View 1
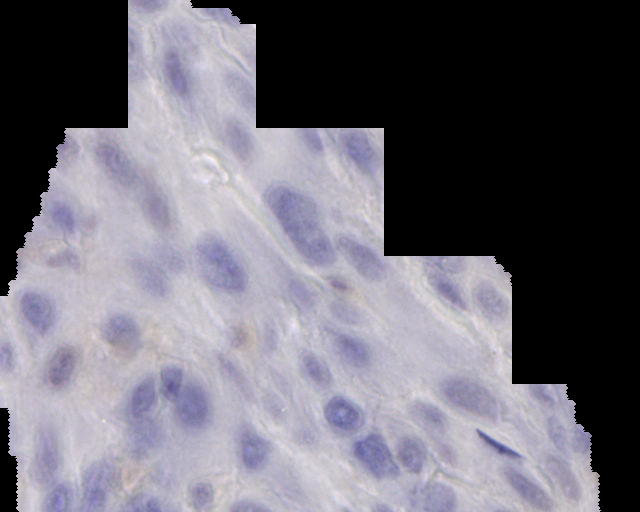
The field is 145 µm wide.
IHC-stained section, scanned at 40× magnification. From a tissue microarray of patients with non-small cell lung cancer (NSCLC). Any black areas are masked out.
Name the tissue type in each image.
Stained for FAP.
Tumor cells.
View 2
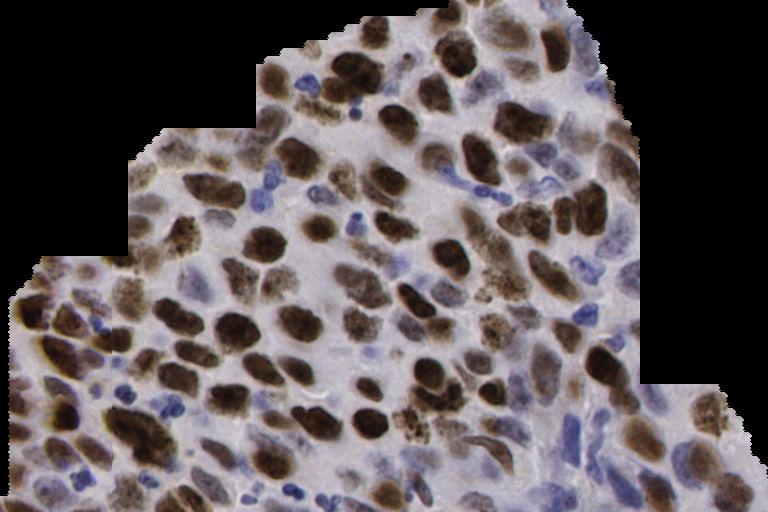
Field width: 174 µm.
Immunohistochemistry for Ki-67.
Tumor cells.
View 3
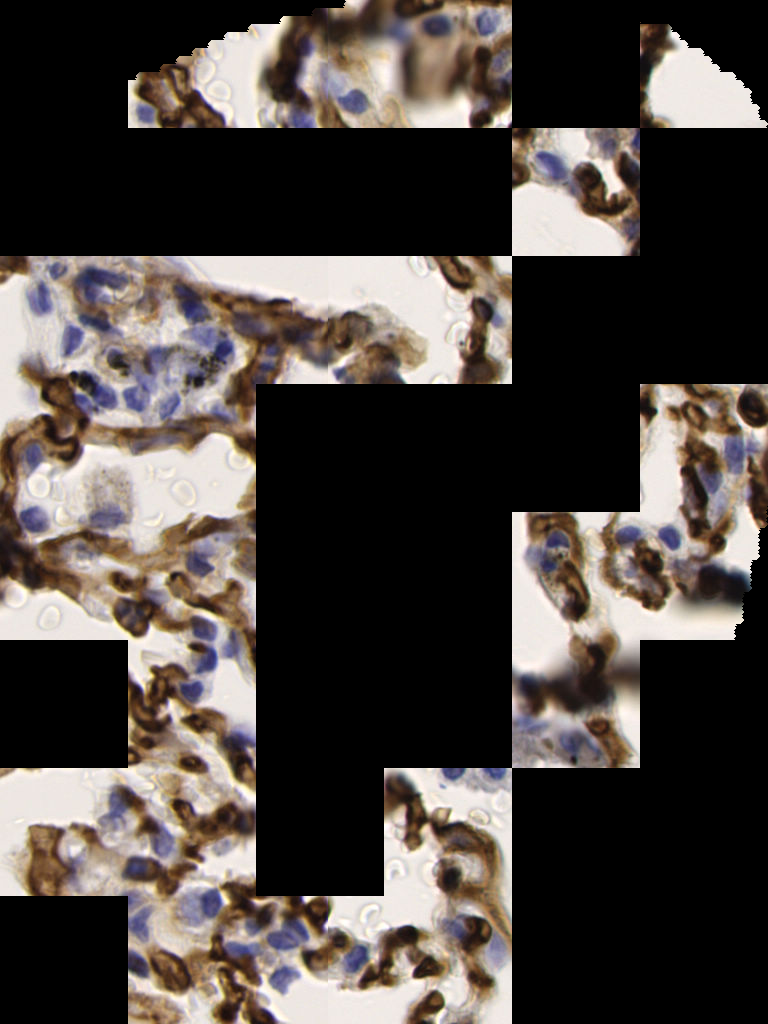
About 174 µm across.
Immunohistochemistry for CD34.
Alveoli.
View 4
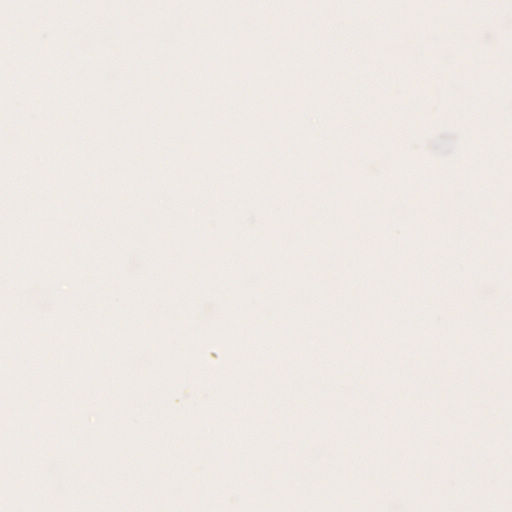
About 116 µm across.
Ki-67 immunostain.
Background.